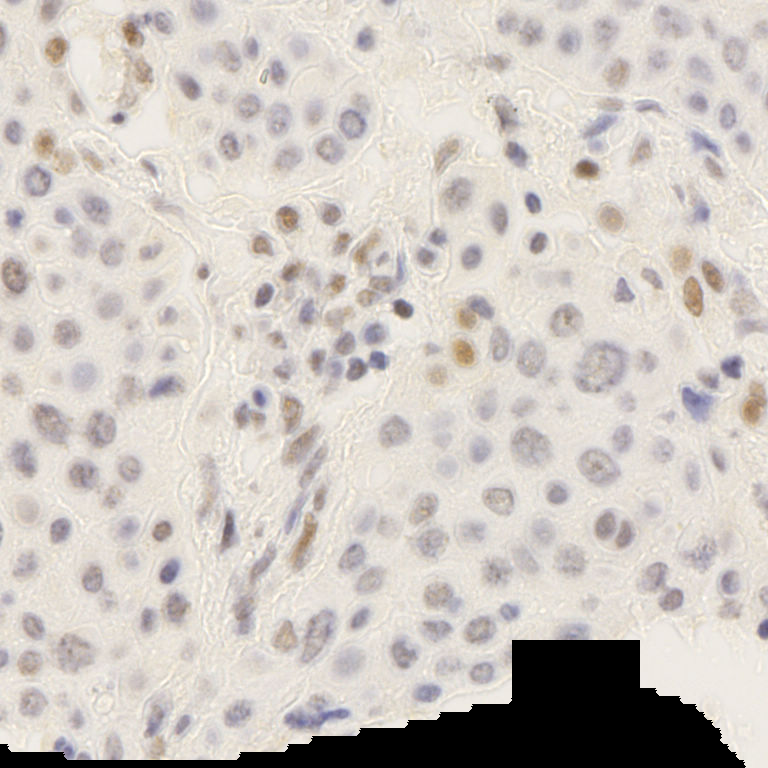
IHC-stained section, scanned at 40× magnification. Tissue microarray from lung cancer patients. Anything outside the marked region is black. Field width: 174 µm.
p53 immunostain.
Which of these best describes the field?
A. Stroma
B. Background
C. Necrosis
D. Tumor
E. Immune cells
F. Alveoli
D. Tumor